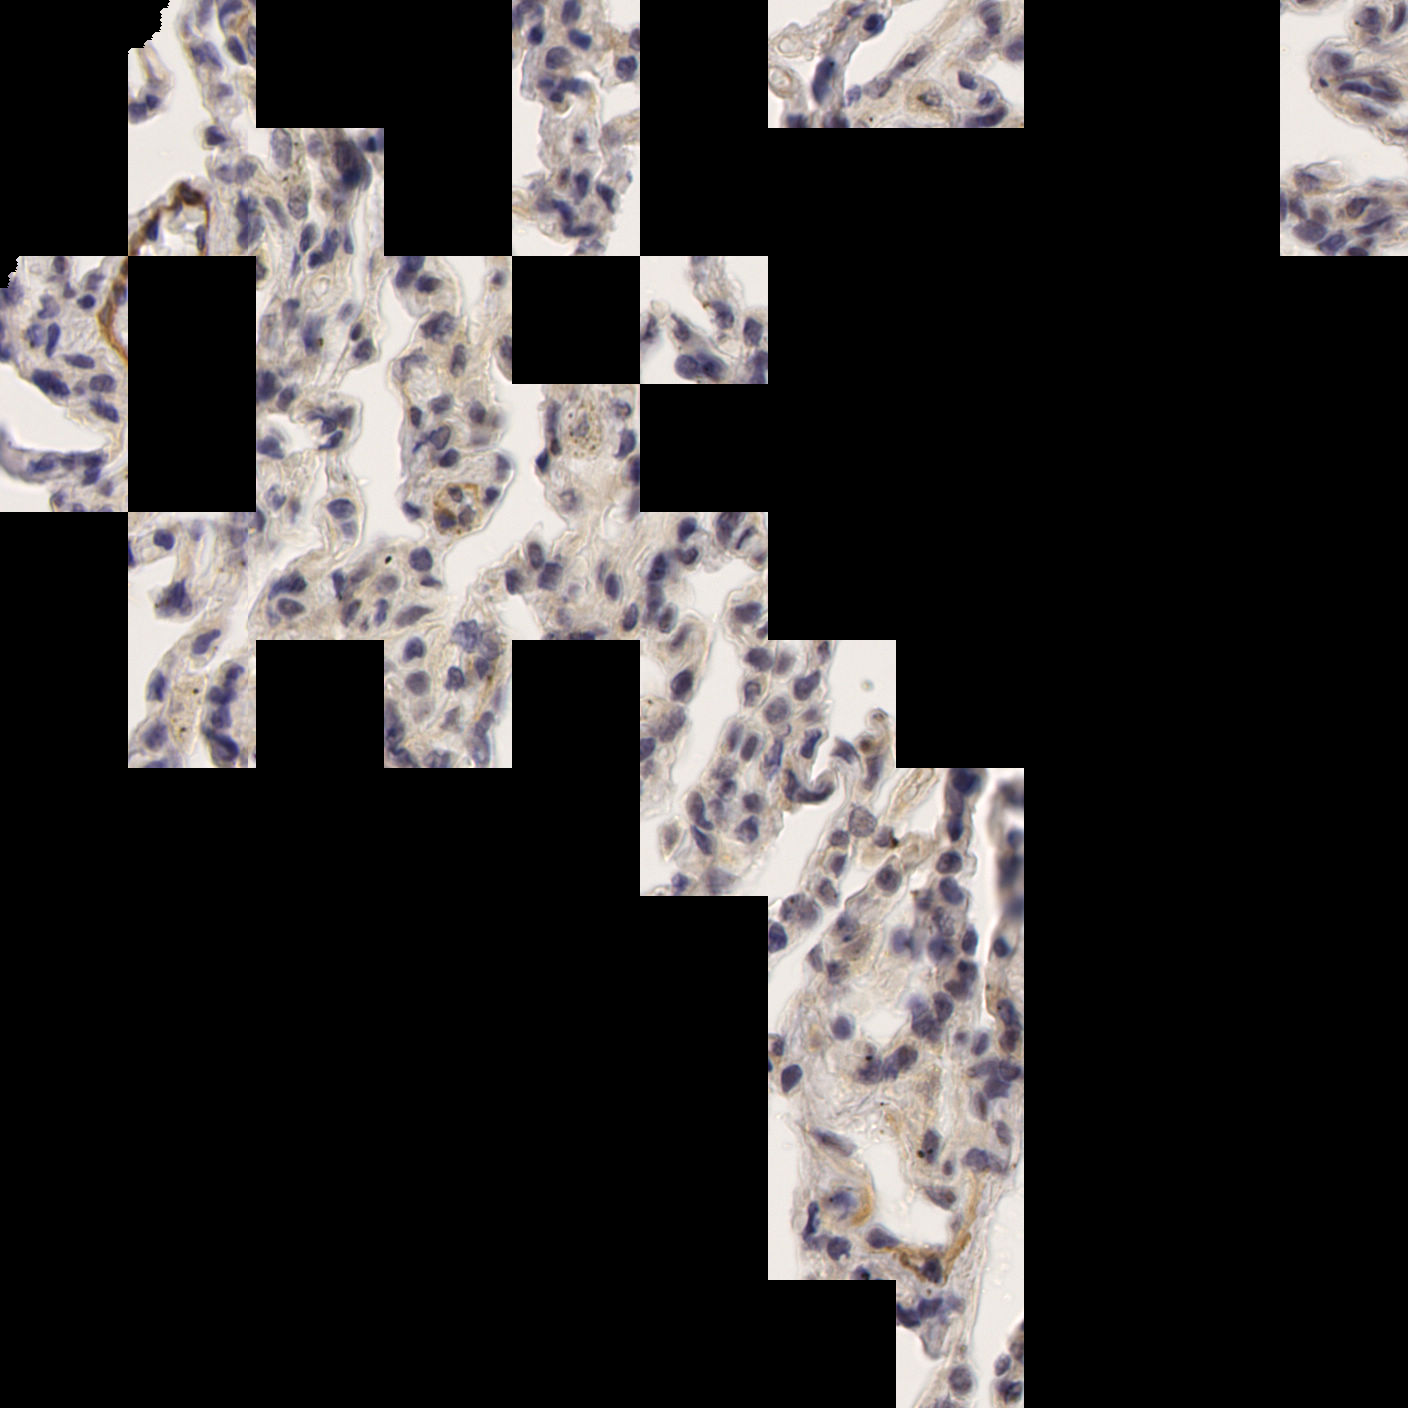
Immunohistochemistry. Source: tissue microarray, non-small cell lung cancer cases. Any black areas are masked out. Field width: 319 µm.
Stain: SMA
Tissue: alveoli